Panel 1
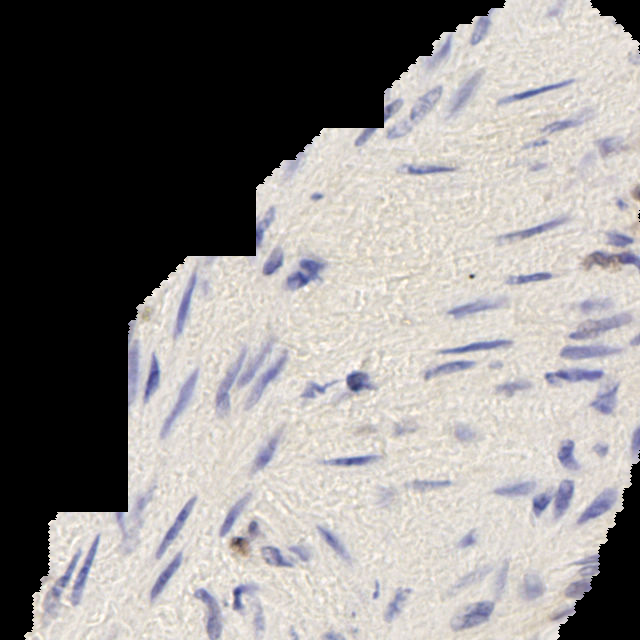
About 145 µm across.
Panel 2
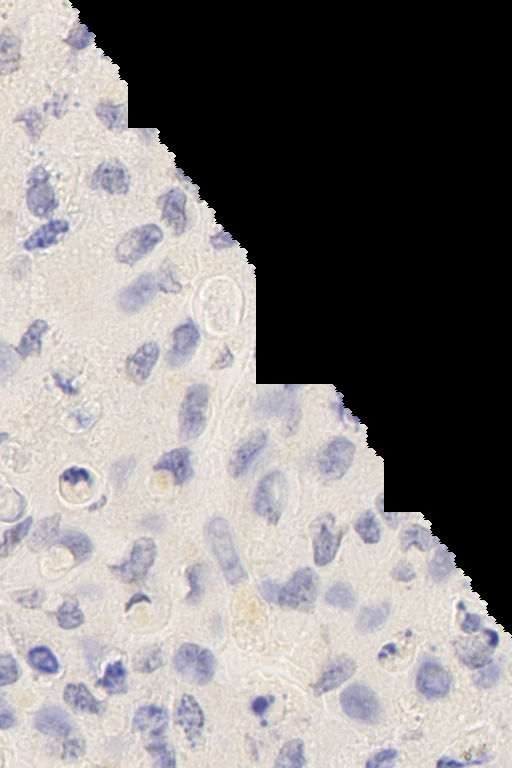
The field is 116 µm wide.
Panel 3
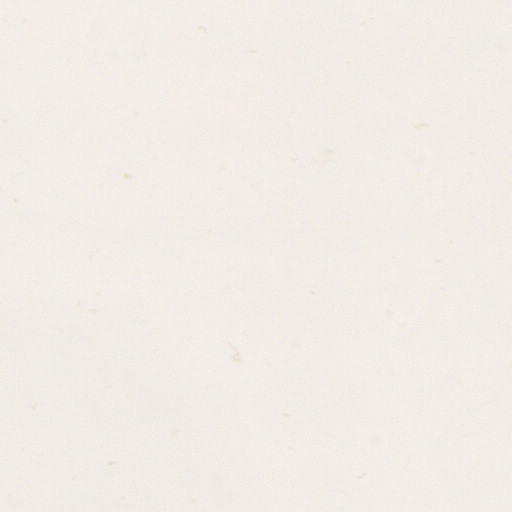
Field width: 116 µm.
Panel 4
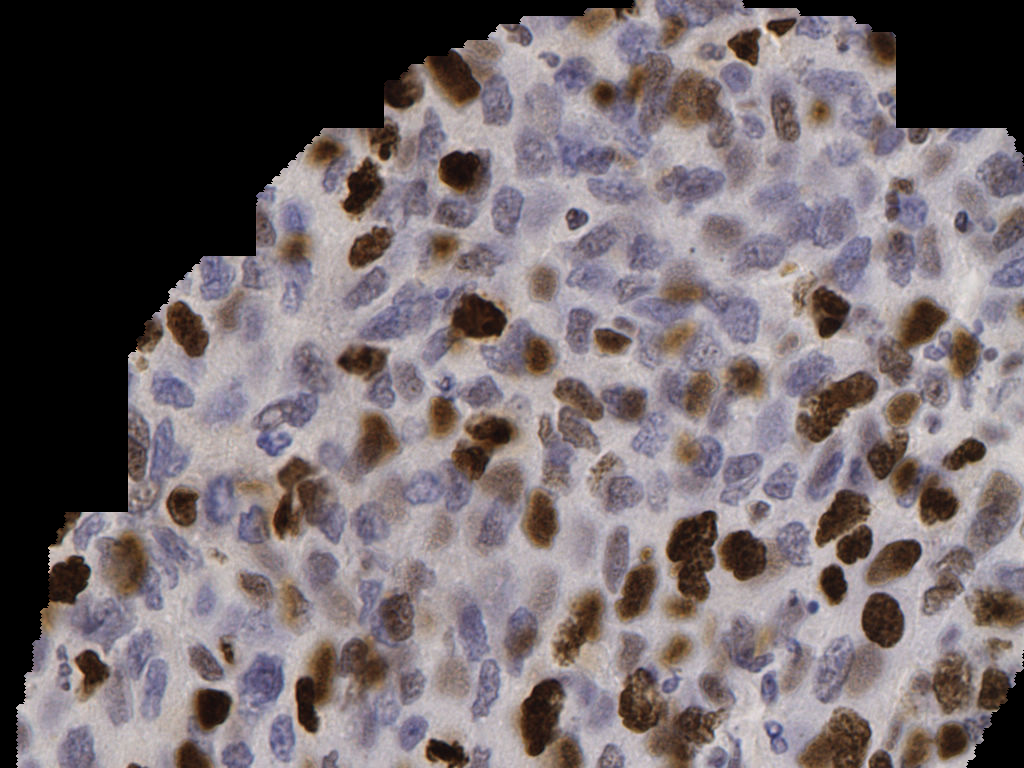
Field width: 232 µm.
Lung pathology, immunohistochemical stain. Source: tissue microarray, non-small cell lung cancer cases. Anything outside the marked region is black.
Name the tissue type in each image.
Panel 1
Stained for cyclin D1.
Stroma.
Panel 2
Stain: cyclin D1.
Tumor tissue.
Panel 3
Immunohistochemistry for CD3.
Background.
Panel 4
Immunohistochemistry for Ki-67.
Tumor tissue.